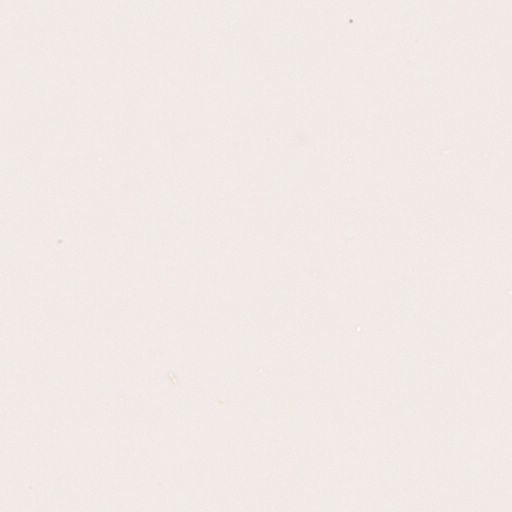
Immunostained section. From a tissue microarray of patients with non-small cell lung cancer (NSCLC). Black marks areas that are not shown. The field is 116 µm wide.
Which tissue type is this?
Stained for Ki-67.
Background.